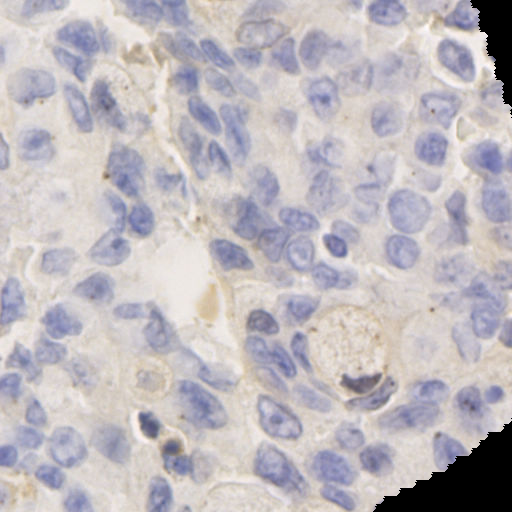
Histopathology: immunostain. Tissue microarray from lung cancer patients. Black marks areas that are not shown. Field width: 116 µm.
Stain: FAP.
This field shows tumor cells.